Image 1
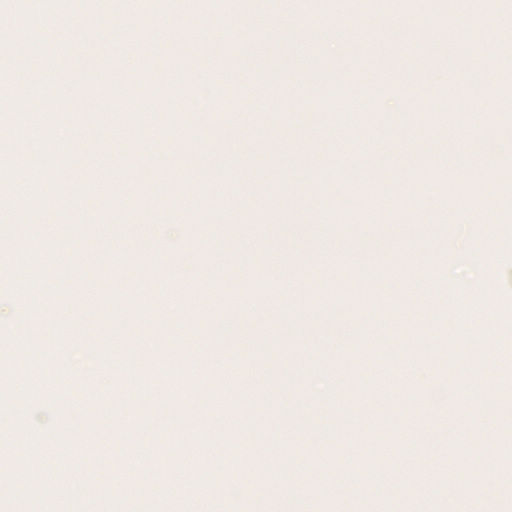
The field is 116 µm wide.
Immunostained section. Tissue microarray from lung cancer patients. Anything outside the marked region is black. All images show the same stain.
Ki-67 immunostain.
Background.
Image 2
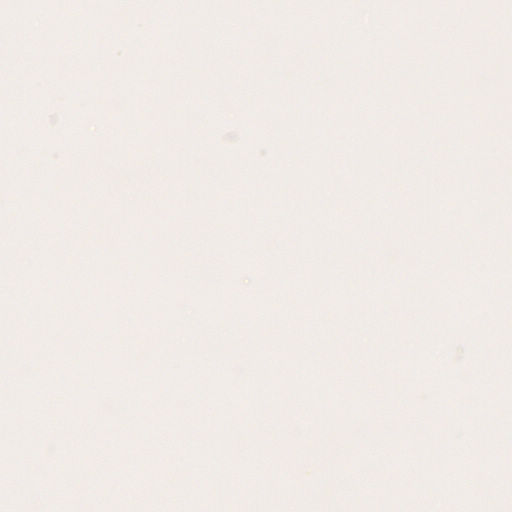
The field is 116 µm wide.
Tissue type: background.
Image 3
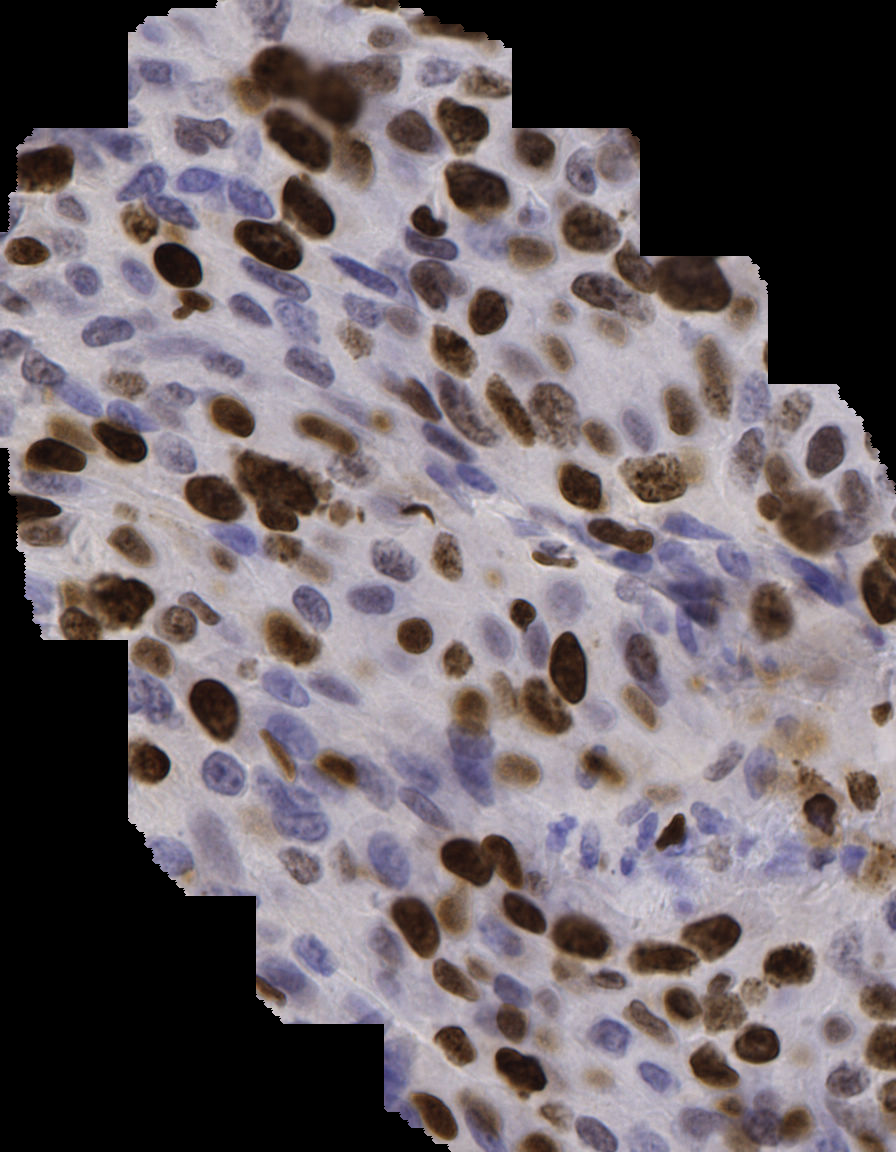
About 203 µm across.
The field consists mainly of tumor tissue.